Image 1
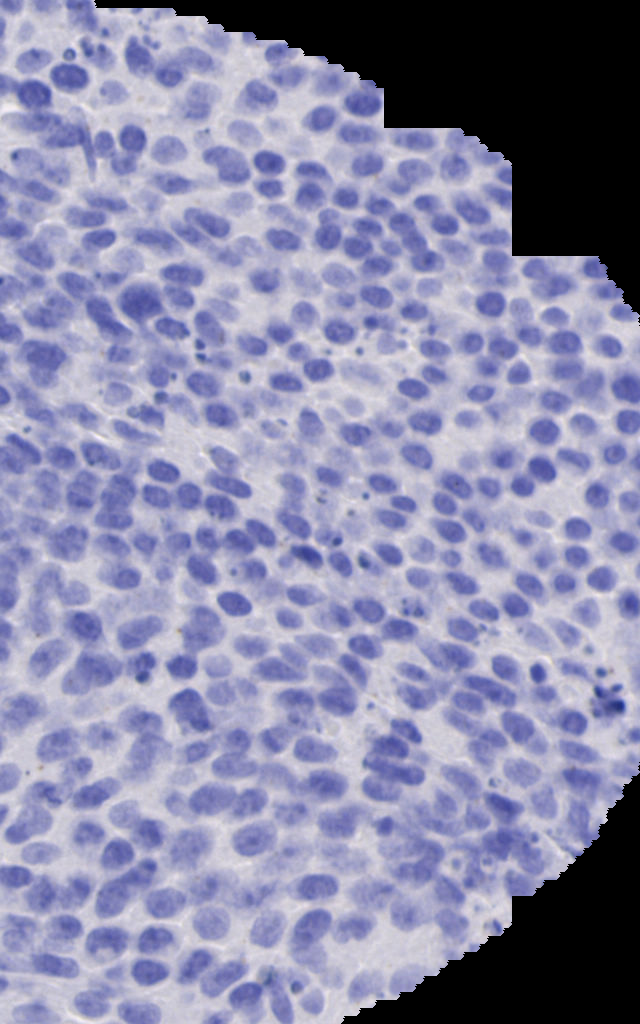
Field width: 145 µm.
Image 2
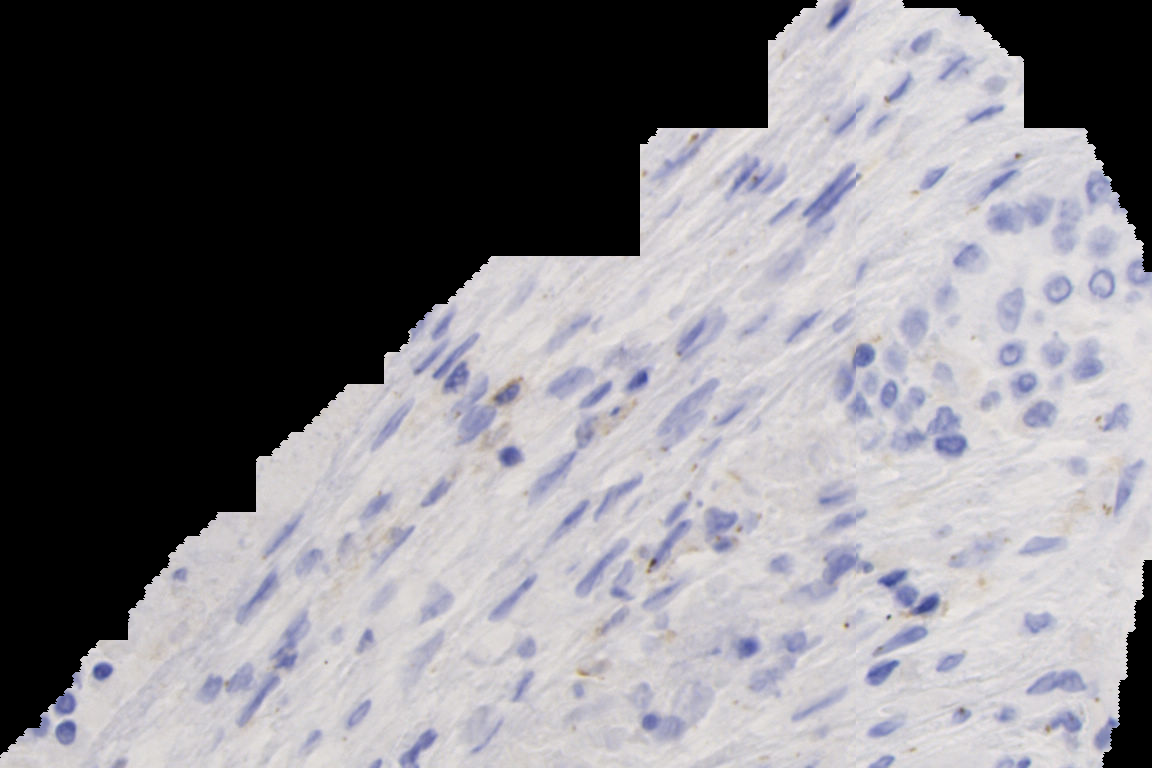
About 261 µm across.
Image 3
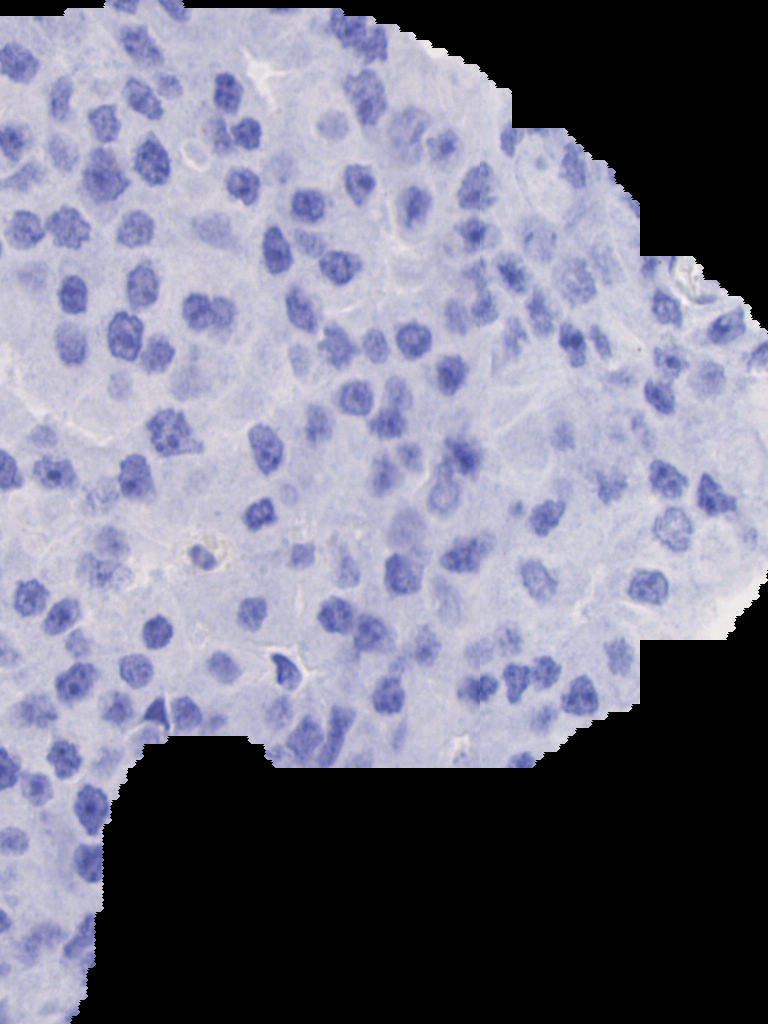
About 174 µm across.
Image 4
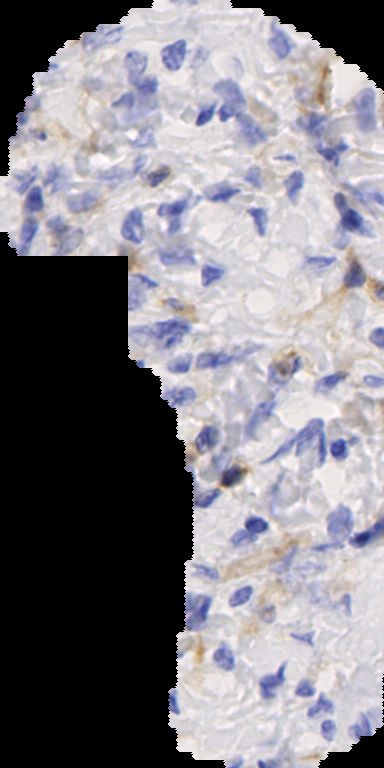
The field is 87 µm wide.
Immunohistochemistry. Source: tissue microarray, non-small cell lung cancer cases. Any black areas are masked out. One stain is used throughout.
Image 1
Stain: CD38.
This field shows tumor cells.
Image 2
Stroma.
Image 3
Tissue type: tumor cells.
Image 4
Predominantly stroma.